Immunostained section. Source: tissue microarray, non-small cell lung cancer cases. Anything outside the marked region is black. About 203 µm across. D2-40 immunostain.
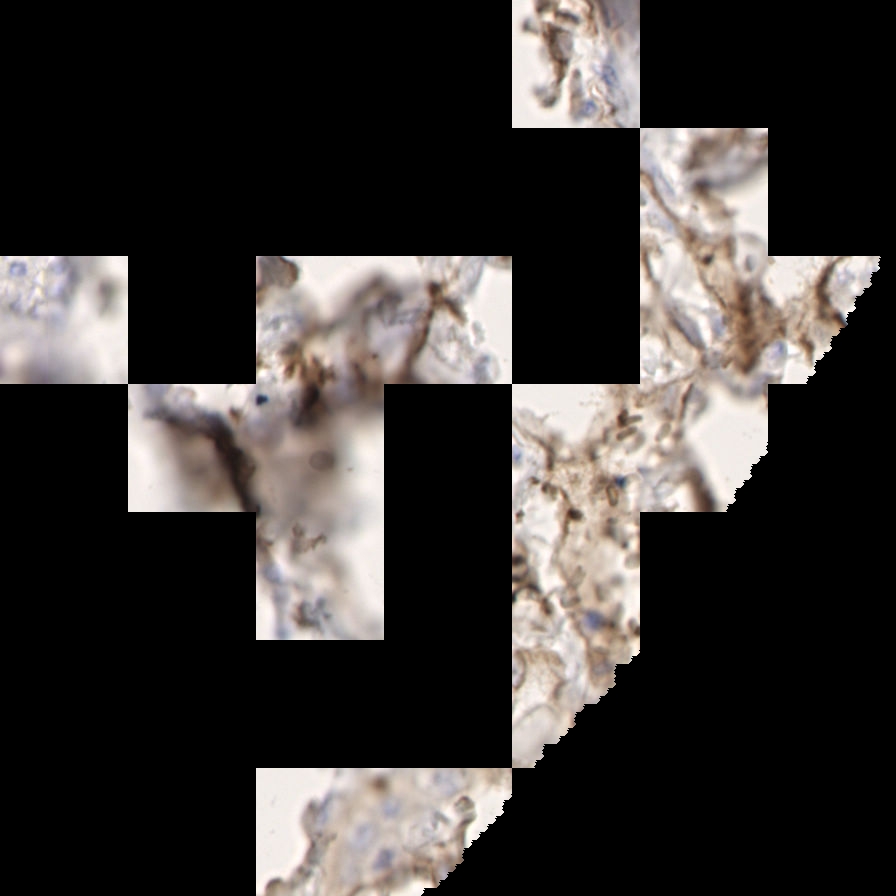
Predominantly alveolar tissue.